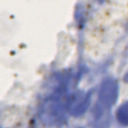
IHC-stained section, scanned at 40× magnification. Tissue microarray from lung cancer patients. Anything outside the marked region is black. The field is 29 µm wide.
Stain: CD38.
{"tissue": "alveoli"}